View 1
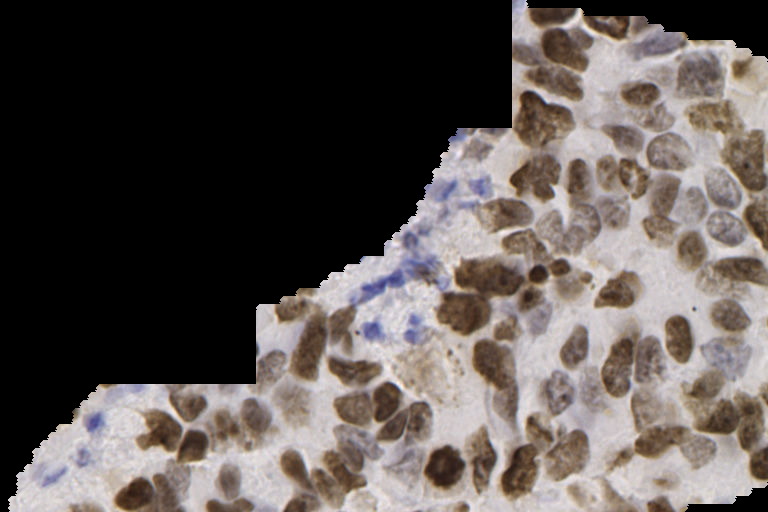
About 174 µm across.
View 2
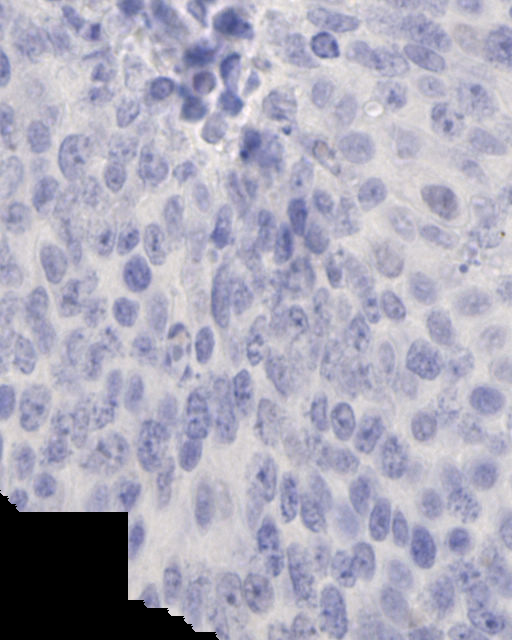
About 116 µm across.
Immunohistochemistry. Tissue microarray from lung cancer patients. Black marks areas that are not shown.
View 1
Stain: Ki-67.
Tumor cells.
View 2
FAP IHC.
The field consists mainly of tumor cells.